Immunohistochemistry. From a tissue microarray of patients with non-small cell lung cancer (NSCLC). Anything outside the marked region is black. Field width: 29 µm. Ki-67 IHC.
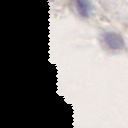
The field consists mainly of alveoli.